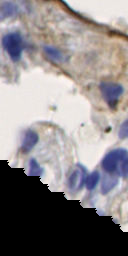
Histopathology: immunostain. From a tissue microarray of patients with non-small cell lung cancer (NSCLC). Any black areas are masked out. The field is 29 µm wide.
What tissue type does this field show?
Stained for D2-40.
Alveoli.